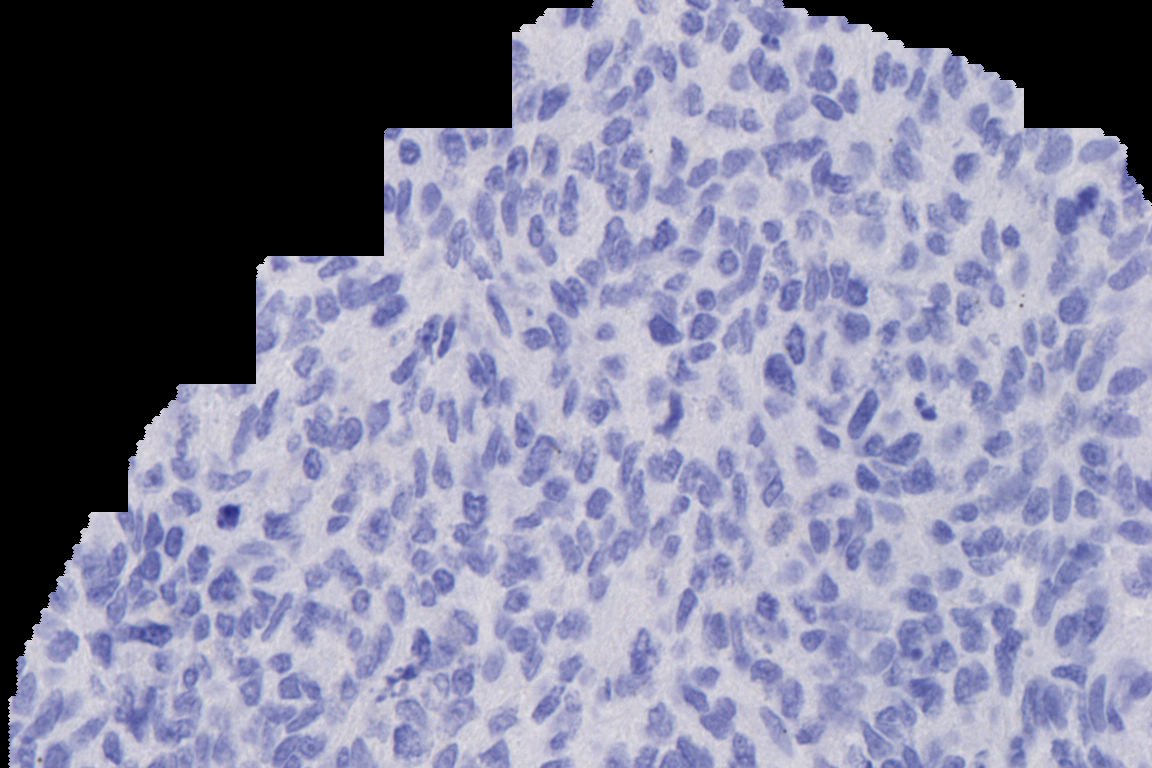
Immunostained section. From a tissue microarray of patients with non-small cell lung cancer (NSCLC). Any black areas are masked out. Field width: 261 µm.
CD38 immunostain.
{"tissue": "tumor"}